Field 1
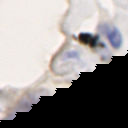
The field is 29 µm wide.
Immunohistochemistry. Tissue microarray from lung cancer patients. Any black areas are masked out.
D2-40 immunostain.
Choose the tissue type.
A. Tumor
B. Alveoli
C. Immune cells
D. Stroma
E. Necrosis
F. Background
B. Alveoli
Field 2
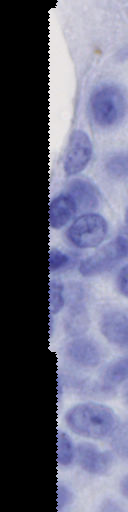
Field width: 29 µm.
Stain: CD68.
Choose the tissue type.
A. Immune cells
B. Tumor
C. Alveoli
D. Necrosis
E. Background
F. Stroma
B. Tumor